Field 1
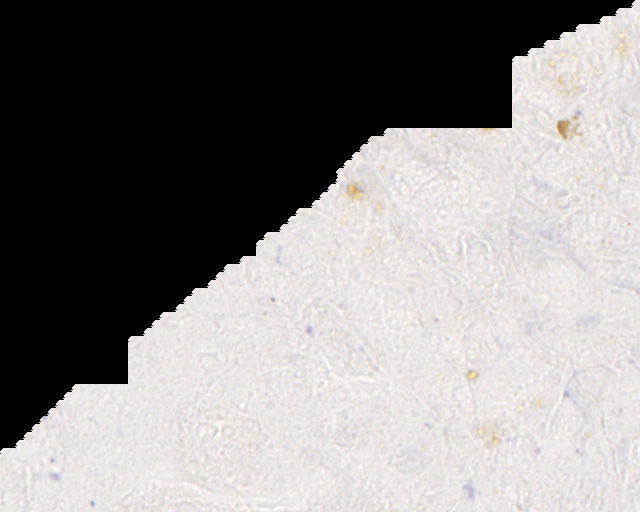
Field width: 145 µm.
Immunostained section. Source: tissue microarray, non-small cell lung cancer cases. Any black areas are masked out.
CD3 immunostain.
{"tissue": "necrosis"}
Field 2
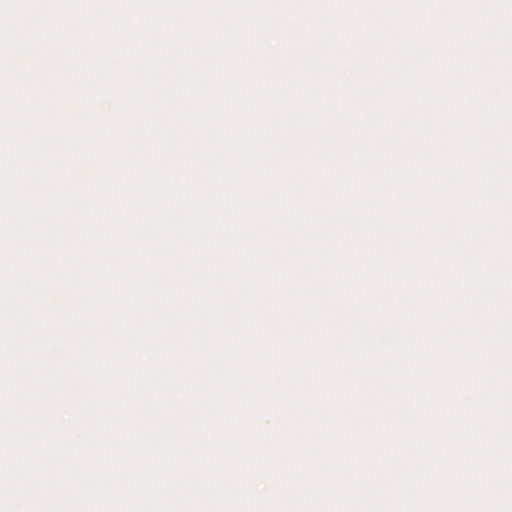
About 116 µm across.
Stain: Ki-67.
{"tissue": "background"}
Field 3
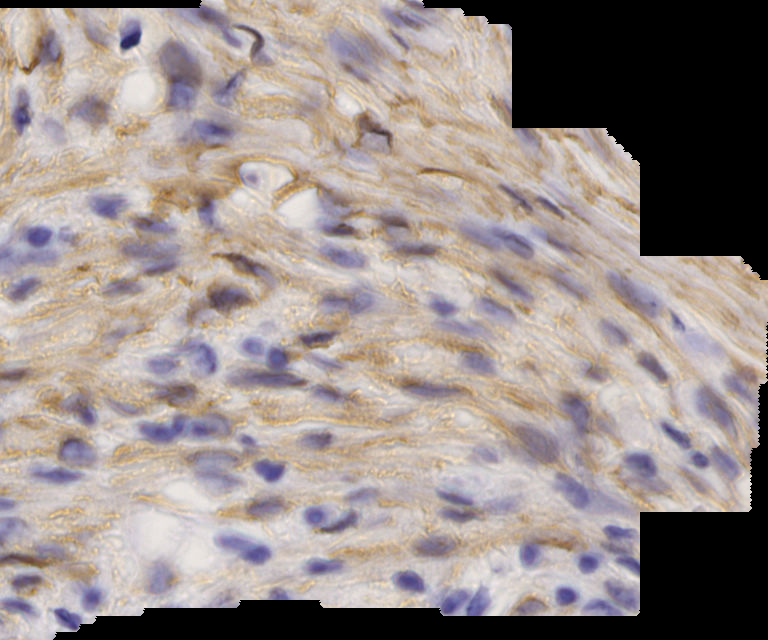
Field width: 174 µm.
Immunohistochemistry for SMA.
{"tissue": "stroma"}
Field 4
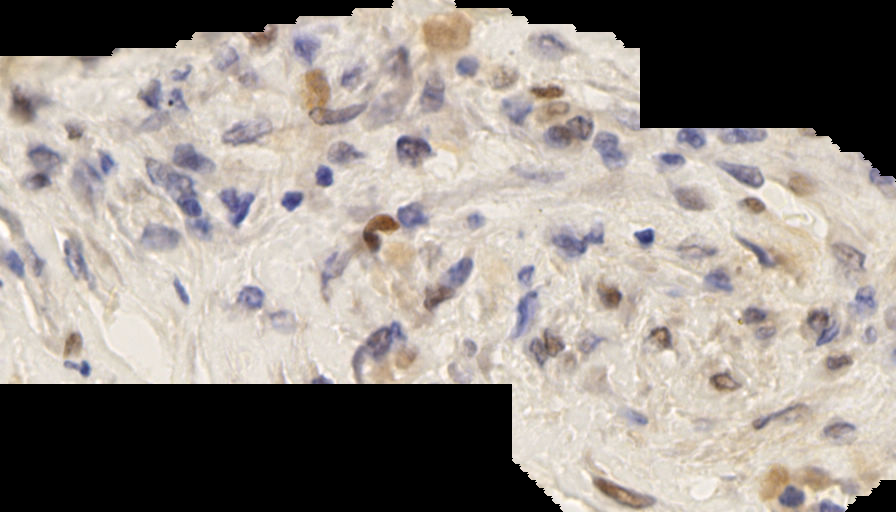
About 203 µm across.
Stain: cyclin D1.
{"tissue": "stroma"}